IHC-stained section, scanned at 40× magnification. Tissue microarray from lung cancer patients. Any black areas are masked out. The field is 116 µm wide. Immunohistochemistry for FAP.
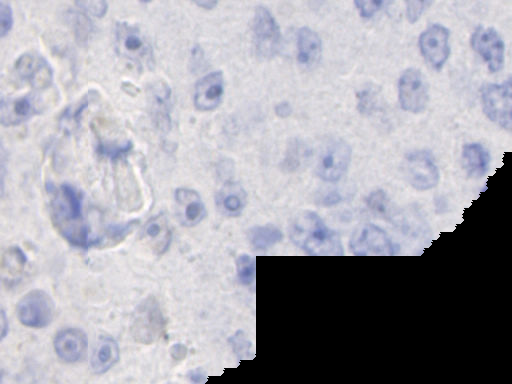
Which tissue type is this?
Tumor tissue.